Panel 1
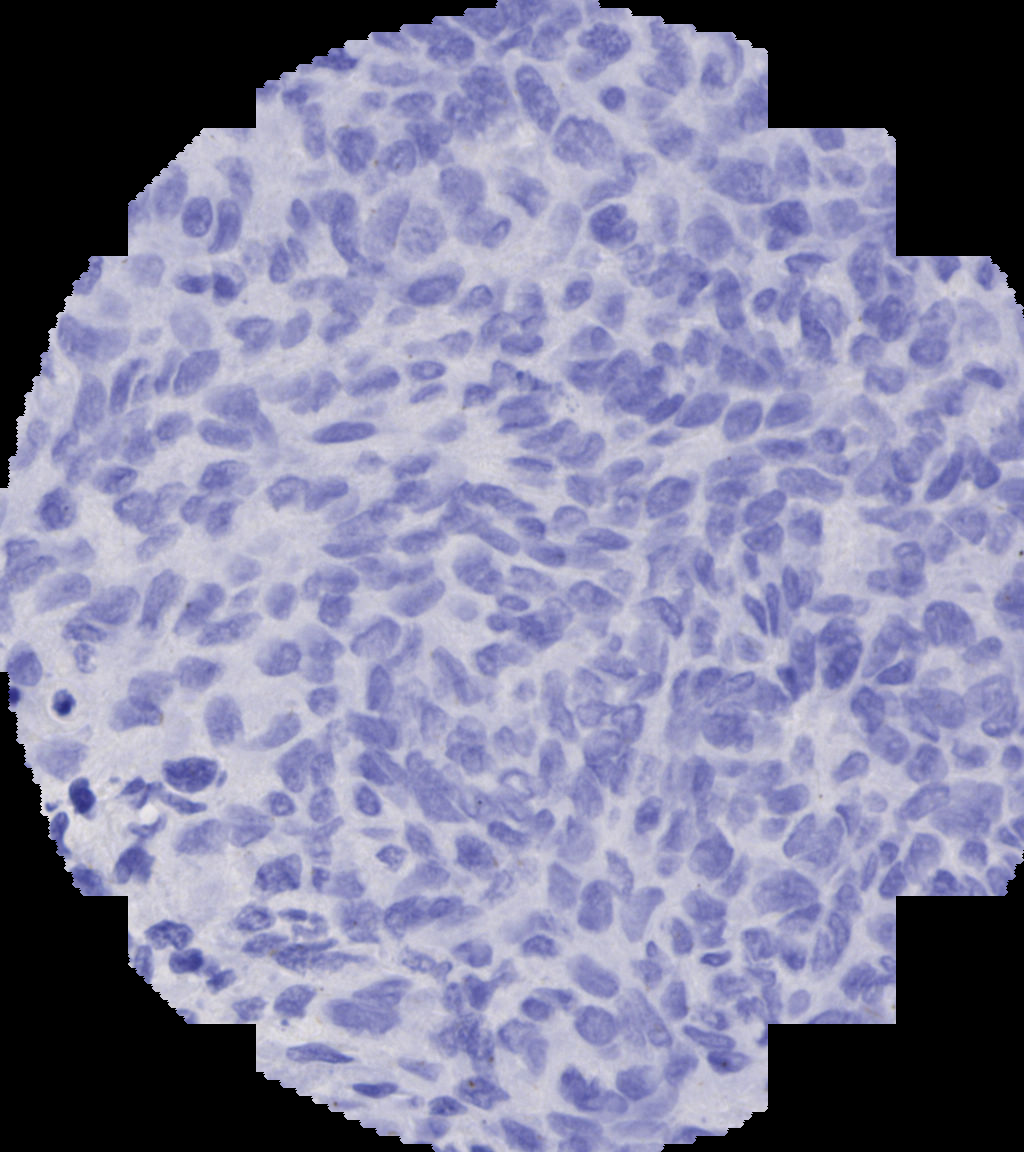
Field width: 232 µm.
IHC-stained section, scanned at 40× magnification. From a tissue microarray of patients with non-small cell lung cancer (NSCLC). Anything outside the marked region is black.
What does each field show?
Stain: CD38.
Tumor tissue.
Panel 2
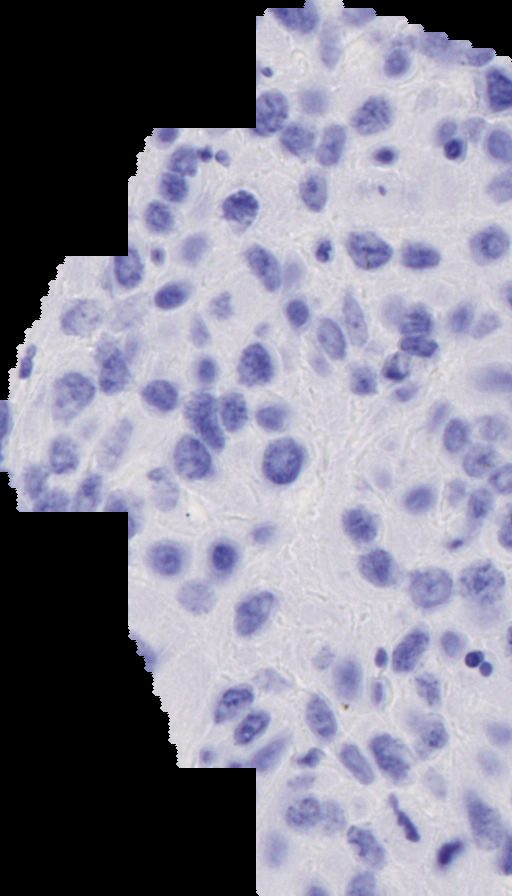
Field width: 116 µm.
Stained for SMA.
Tumor tissue.
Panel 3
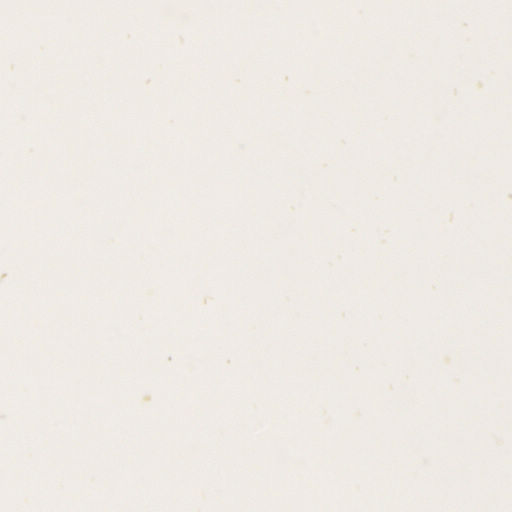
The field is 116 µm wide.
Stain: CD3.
Background.